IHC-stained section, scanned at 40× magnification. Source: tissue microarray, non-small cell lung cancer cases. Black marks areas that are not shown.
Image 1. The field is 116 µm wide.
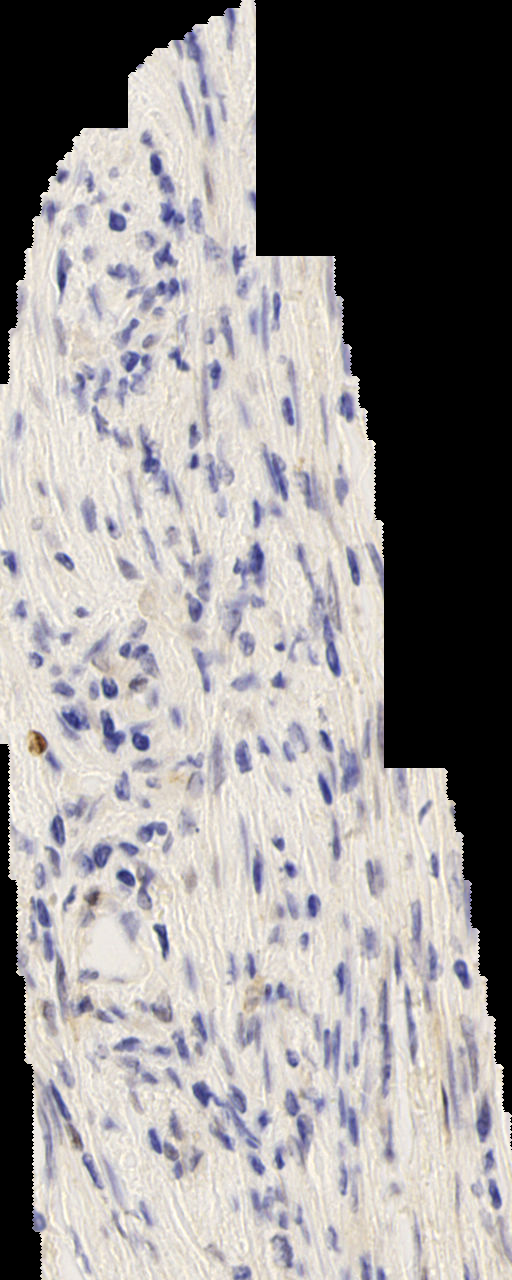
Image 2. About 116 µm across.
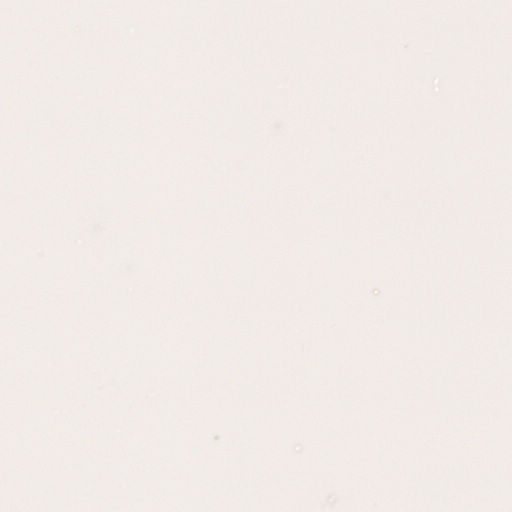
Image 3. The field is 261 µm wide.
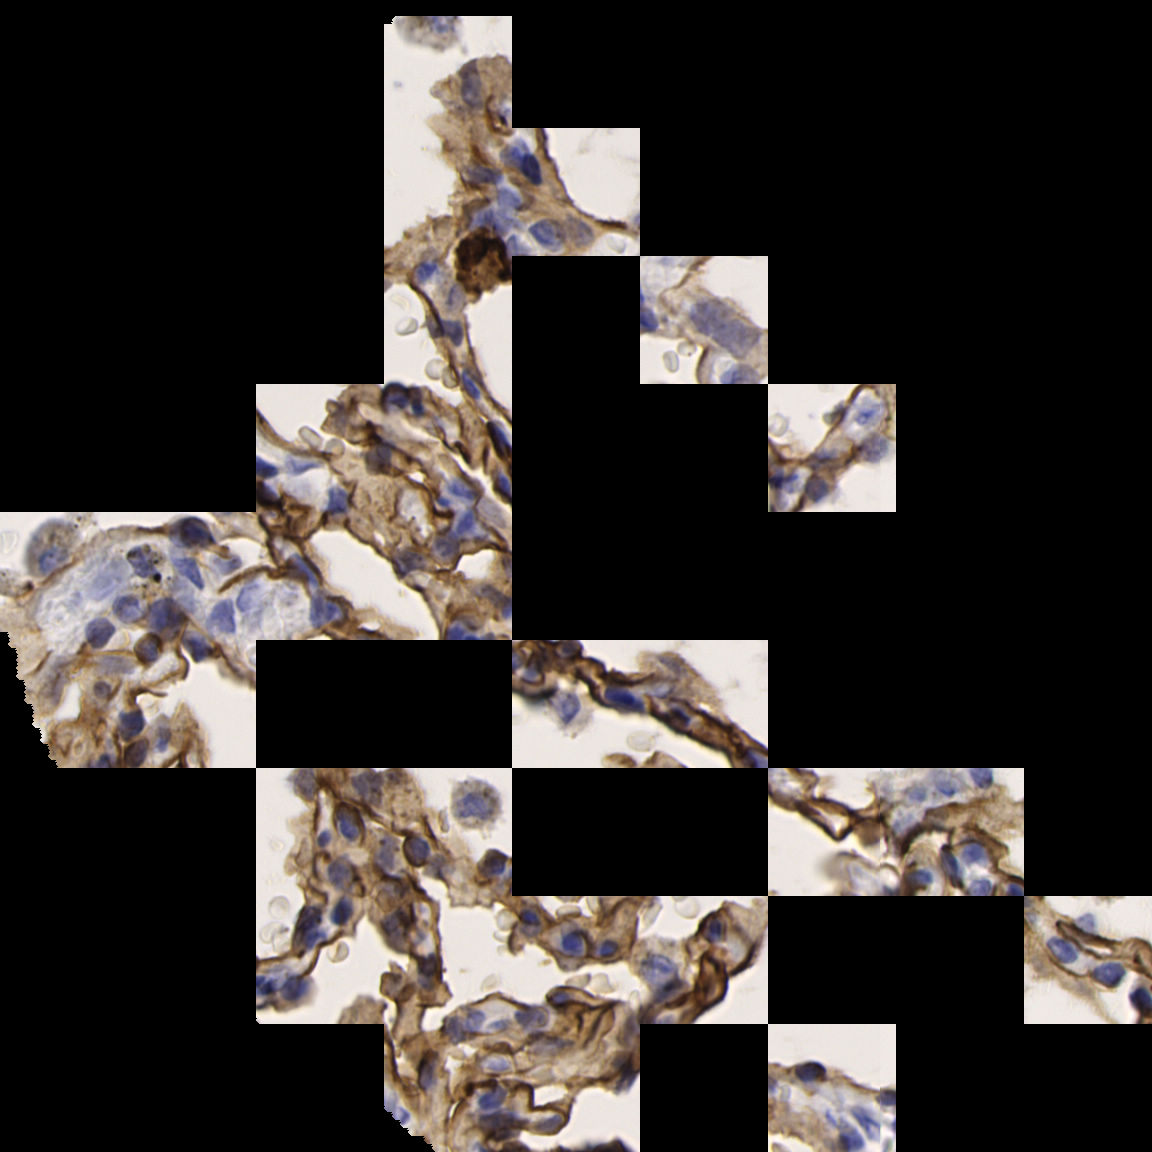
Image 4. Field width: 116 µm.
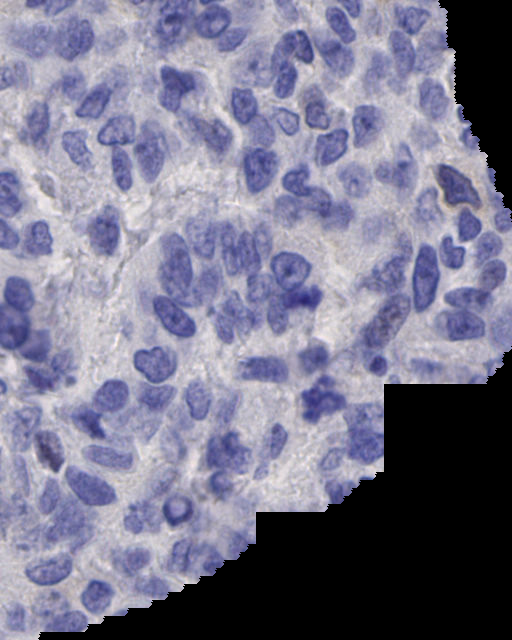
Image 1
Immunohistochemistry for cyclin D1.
{"tissue": "stroma"}
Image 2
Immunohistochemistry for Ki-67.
{"tissue": "background"}
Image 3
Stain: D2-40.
{"tissue": "alveoli"}
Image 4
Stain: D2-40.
{"tissue": "tumor"}